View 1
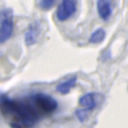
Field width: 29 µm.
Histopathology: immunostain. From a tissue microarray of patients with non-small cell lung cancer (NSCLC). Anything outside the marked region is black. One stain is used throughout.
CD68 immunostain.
The region was marked as alveoli.
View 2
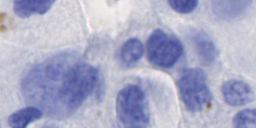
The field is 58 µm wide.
Tissue type: alveoli.